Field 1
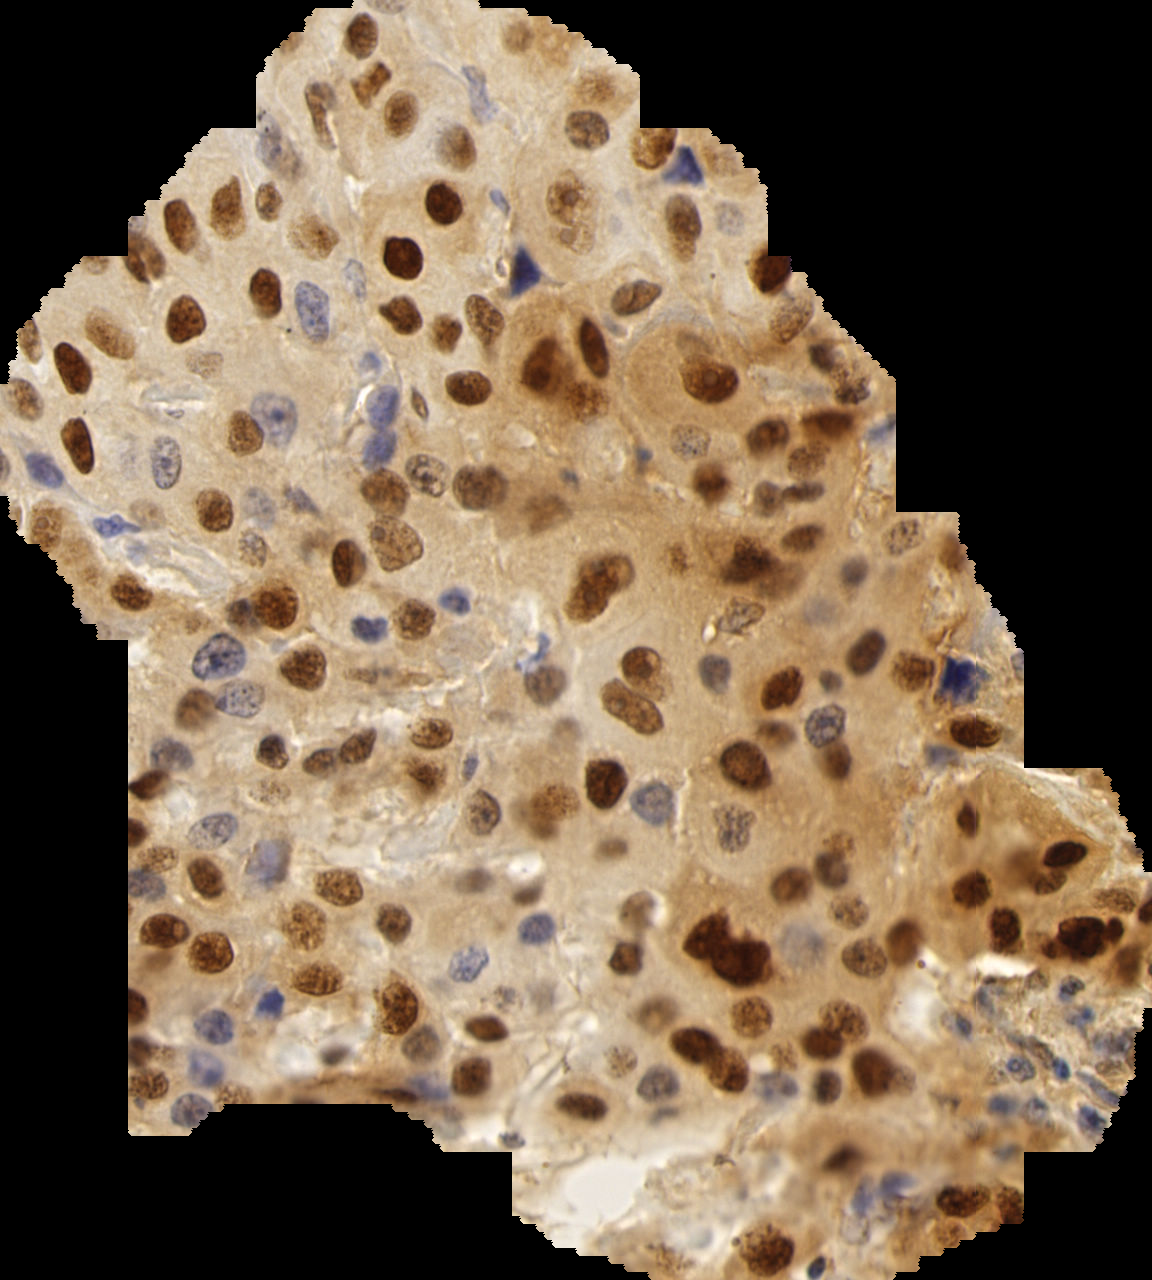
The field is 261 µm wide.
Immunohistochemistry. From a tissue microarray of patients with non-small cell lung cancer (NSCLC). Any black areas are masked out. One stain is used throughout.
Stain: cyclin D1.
Predominantly tumor cells.
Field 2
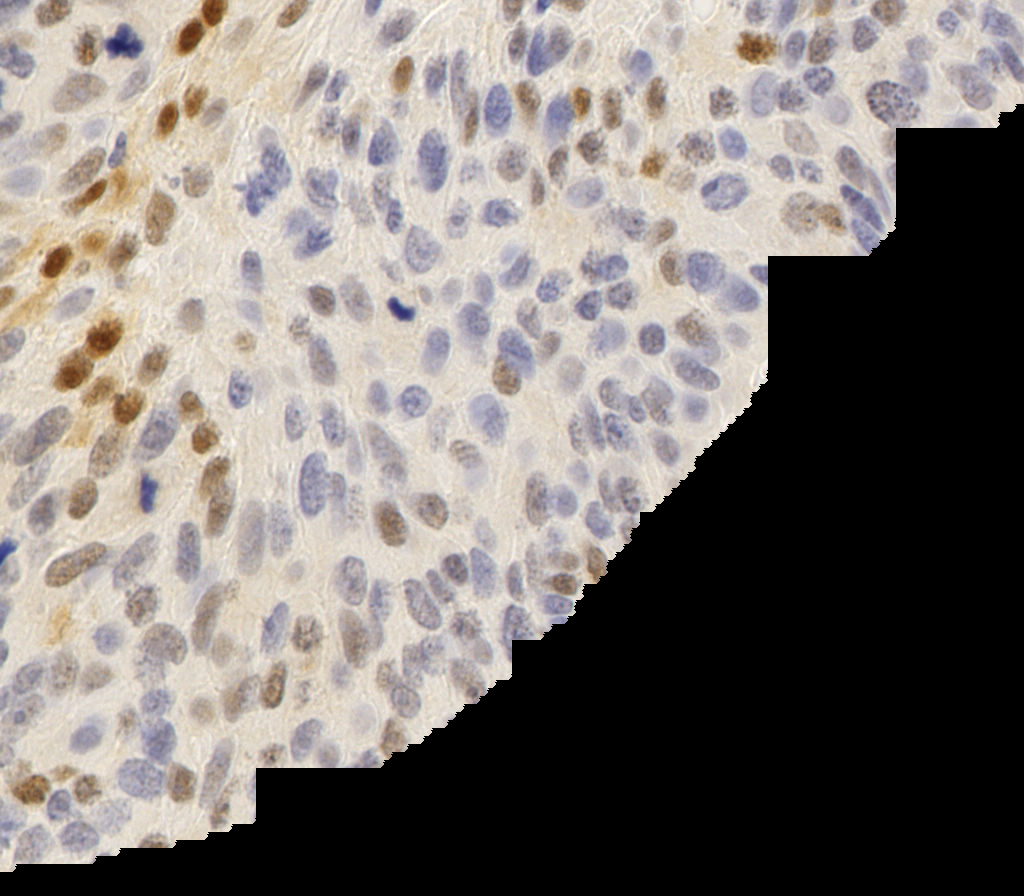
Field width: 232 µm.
The field consists mainly of tumor cells.